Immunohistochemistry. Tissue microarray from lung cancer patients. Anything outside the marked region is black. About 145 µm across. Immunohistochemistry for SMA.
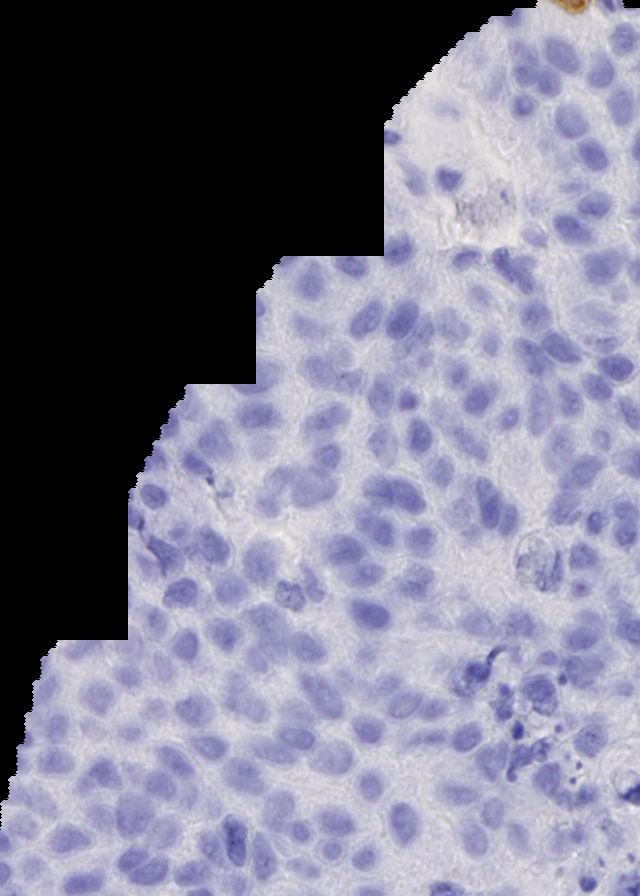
{"tissue": "tumor"}